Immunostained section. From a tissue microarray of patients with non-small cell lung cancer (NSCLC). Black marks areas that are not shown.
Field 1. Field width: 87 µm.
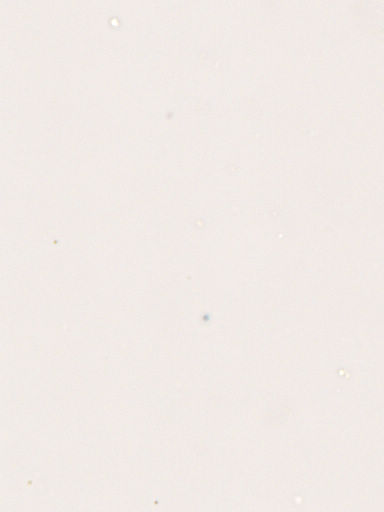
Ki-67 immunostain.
{"tissue": "background"}
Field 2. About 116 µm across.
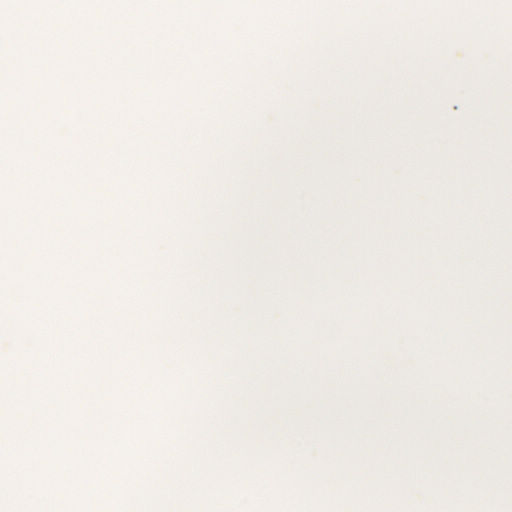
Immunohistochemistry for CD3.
{"tissue": "background"}
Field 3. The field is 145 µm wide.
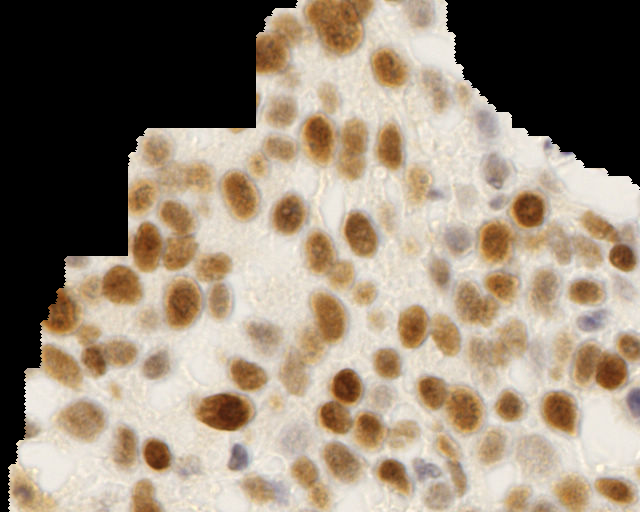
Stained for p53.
{"tissue": "tumor"}